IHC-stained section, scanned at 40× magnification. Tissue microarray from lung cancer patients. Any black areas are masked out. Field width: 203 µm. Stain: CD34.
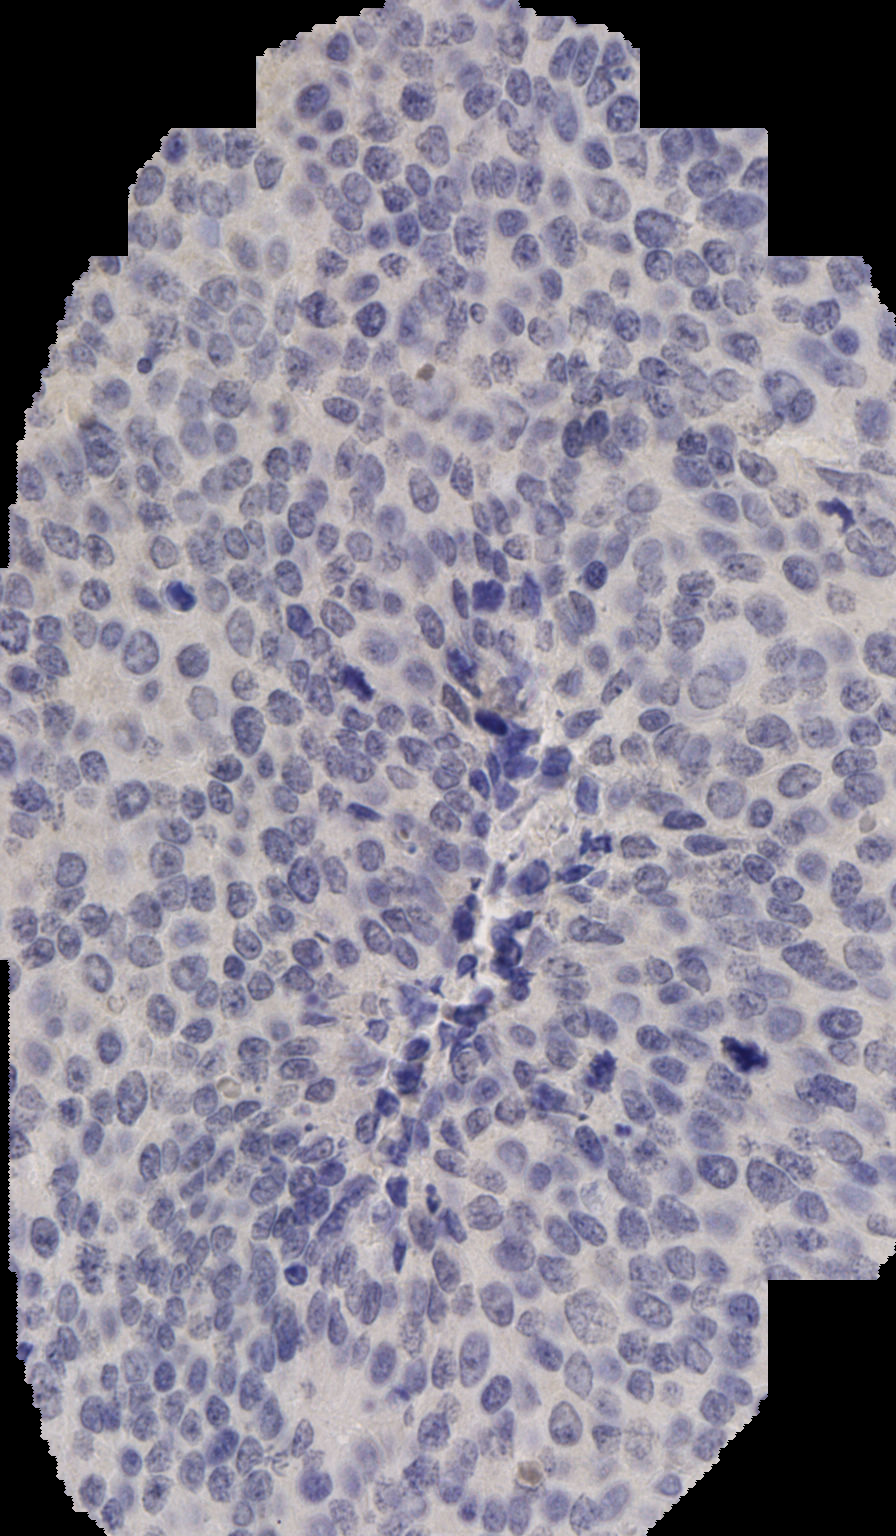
Tissue: tumor